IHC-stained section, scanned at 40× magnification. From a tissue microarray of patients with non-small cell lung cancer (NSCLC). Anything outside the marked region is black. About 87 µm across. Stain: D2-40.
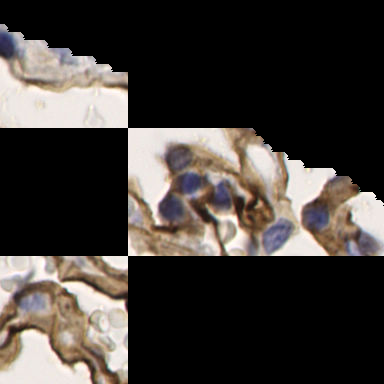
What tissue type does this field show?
Alveoli.